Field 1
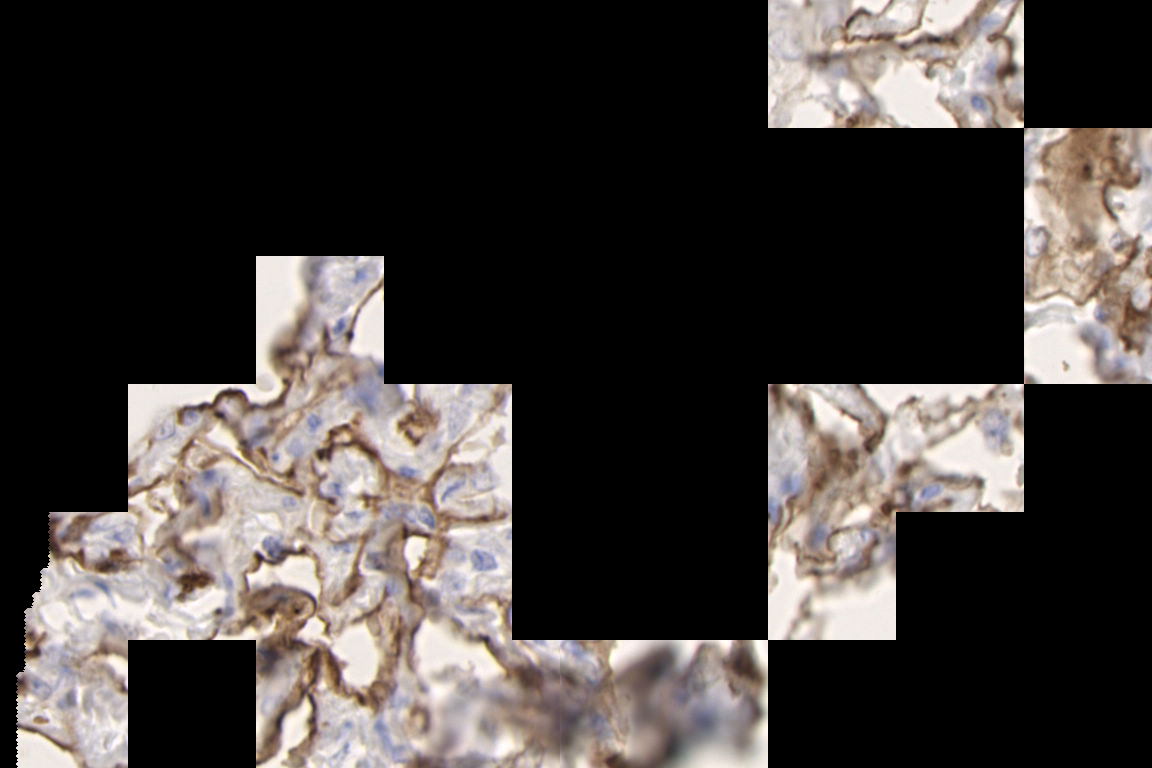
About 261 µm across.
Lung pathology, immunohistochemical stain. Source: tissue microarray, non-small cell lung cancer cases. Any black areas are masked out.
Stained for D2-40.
Alveoli.
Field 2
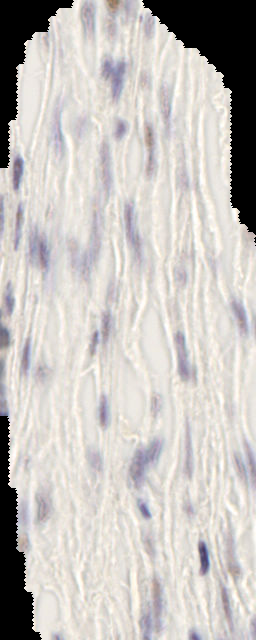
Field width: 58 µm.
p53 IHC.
Stroma.